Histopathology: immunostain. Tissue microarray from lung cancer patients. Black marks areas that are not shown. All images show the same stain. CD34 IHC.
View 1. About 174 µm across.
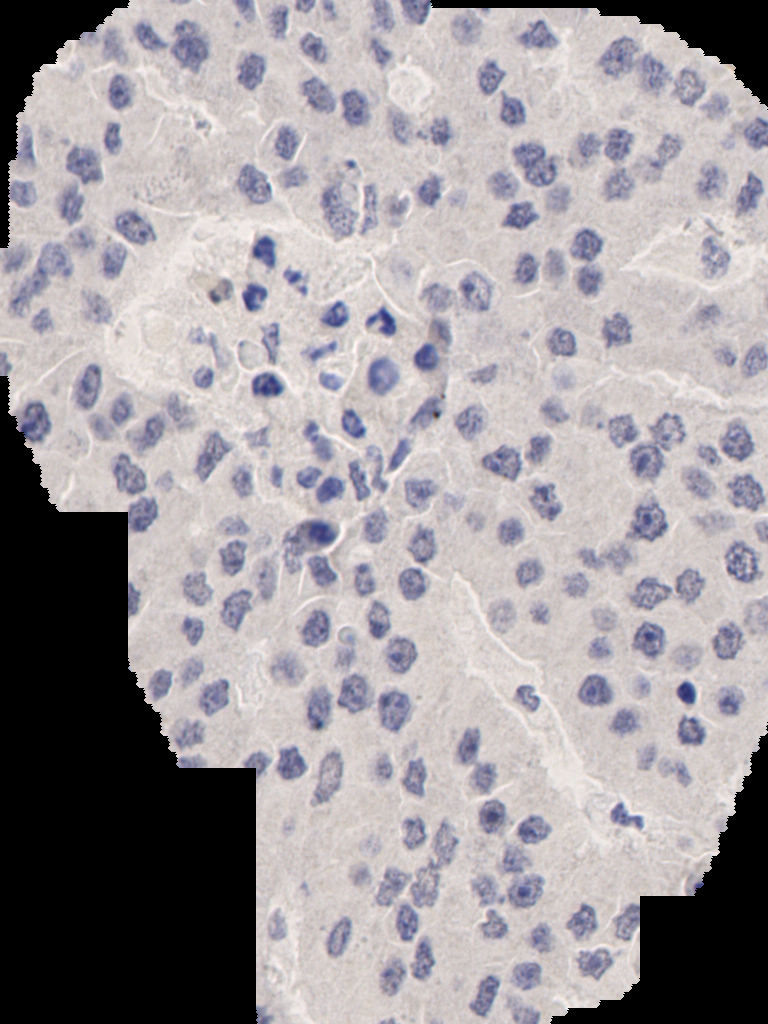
Tissue type: tumor.
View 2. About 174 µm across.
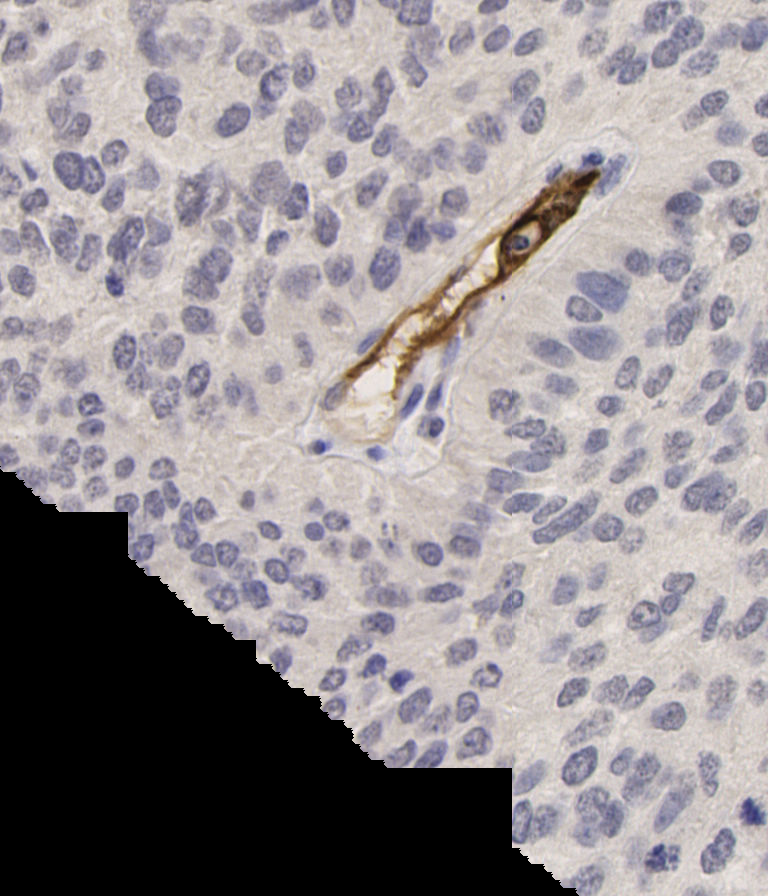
Predominantly tumor.
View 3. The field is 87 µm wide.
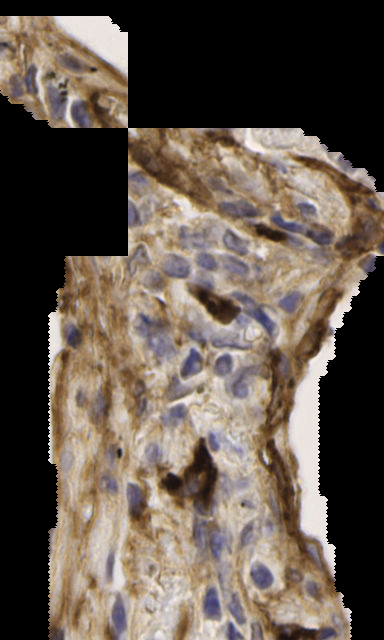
Stromal tissue.